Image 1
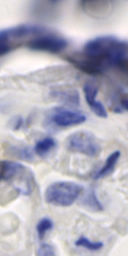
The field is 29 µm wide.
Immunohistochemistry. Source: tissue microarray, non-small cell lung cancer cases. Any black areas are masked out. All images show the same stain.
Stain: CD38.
Tissue type: alveoli.
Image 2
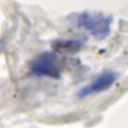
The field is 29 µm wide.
The field consists mainly of alveoli.